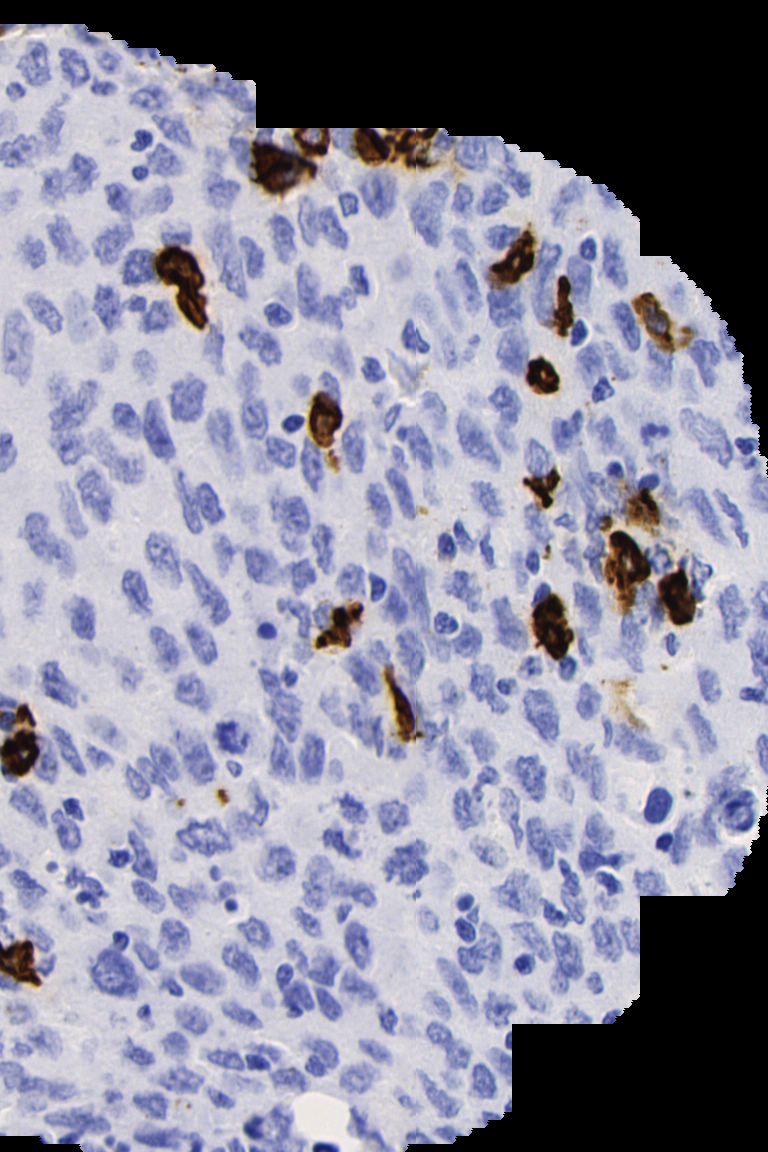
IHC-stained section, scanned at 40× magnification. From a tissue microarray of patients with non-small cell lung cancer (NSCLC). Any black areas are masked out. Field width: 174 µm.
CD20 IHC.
This field shows tumor cells.